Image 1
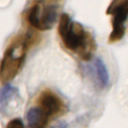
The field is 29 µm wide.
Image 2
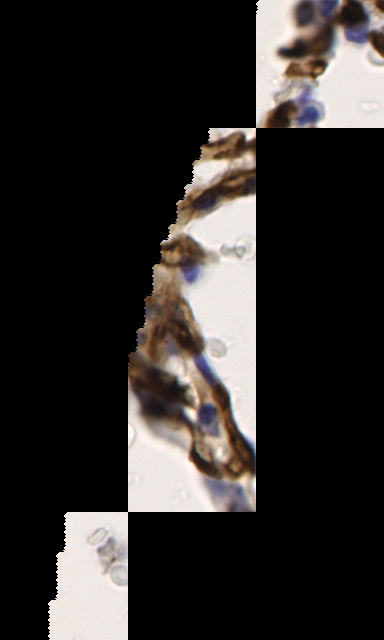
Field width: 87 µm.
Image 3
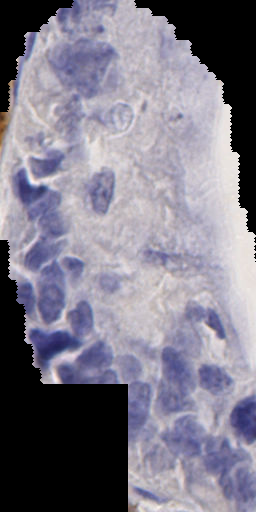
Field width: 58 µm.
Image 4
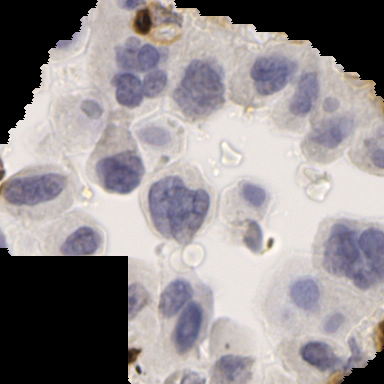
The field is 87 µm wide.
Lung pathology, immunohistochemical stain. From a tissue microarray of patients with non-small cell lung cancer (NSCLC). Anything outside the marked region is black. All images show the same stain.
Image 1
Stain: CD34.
Alveoli.
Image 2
The field consists mainly of alveoli.
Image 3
Tissue type: tumor cells.
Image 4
Predominantly tumor cells.